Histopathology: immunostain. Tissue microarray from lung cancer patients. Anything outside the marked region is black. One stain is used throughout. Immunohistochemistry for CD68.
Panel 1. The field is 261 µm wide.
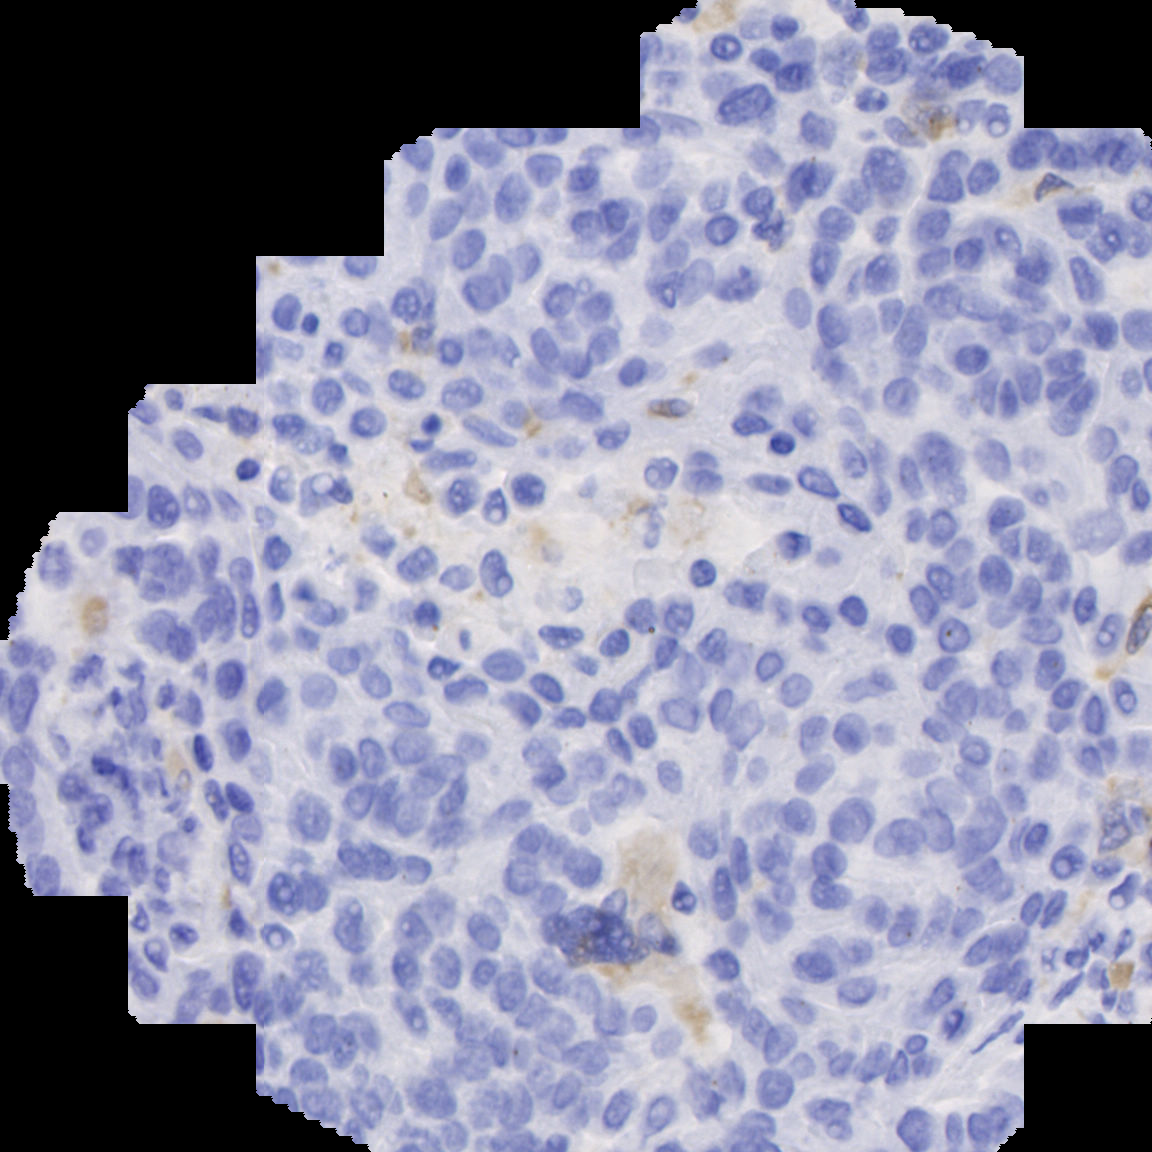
The region was marked as tumor.
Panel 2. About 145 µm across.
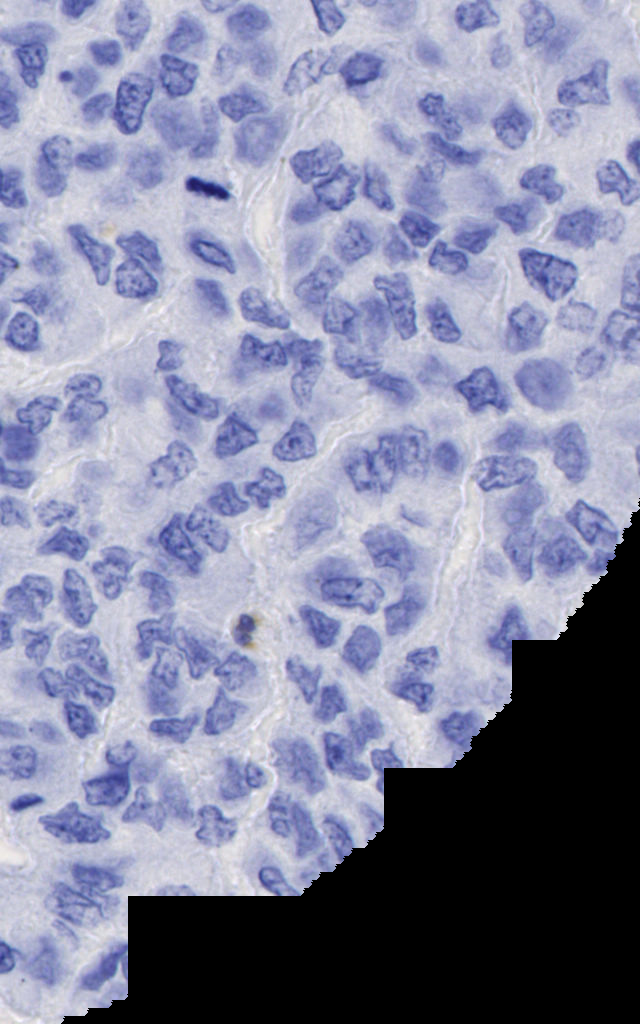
This field shows tumor.
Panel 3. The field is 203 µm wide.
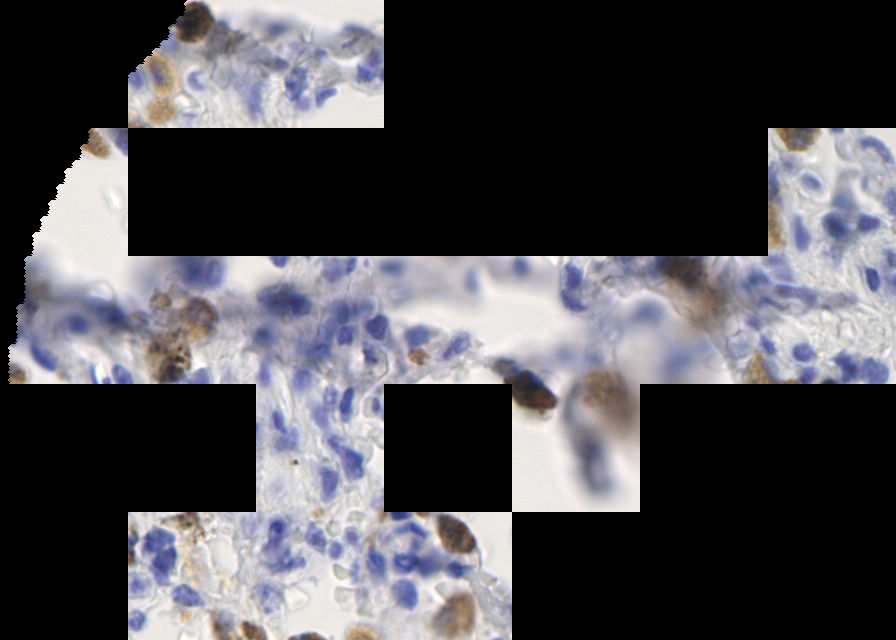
Tissue type: alveolar tissue.